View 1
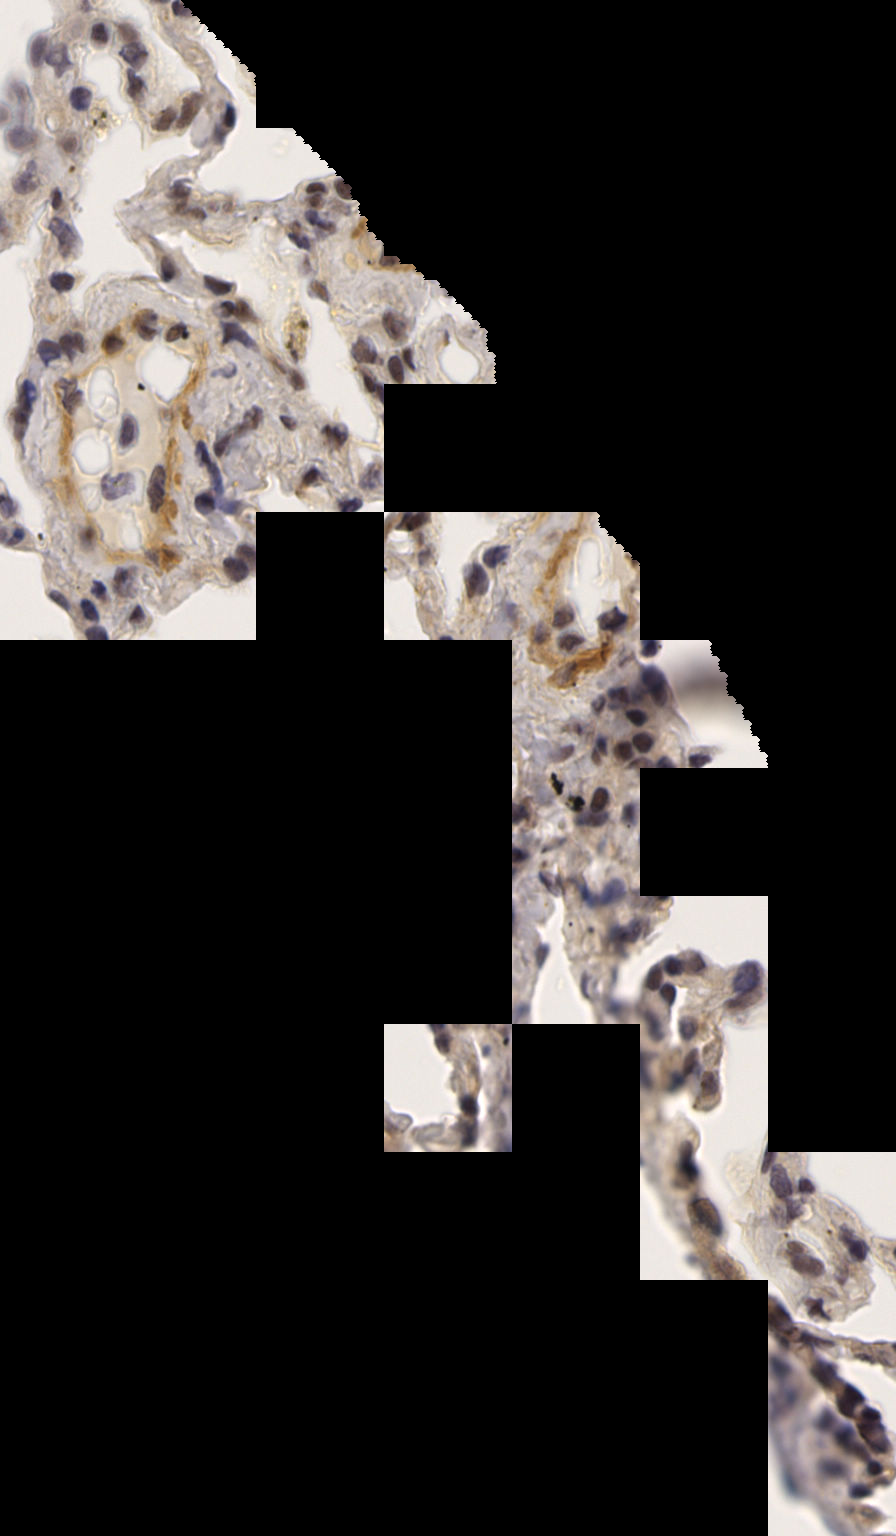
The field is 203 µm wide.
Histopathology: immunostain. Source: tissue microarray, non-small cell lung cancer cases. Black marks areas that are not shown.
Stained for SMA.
This field shows alveoli.
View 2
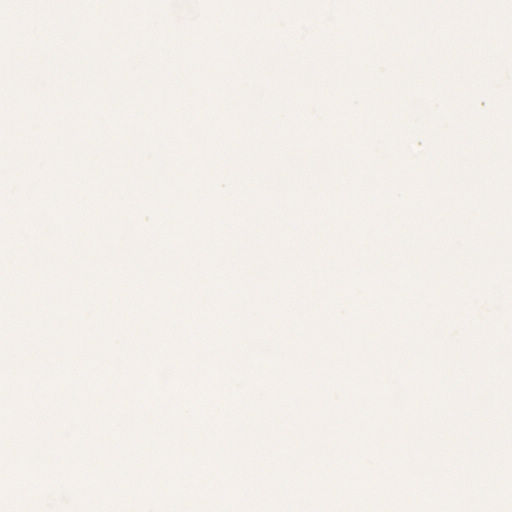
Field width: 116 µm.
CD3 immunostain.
Background.